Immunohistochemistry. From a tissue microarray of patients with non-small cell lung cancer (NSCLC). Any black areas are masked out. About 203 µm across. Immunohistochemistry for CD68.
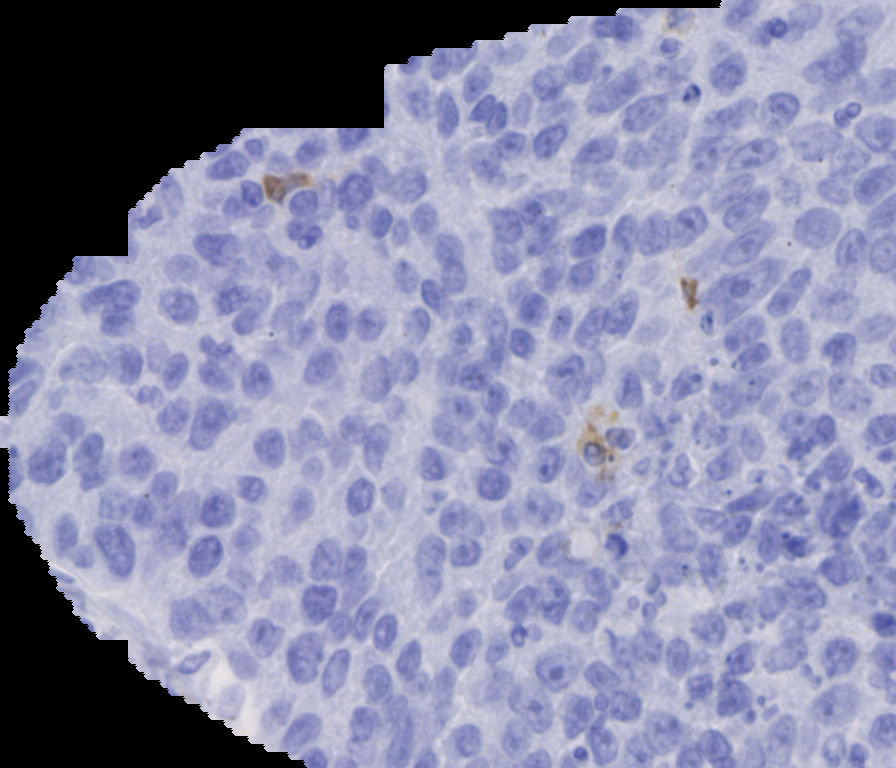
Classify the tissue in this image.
Tumor cells.